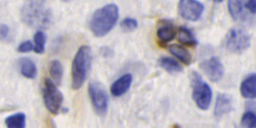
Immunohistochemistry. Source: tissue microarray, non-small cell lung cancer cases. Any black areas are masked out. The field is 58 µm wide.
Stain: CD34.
The field consists mainly of alveoli.